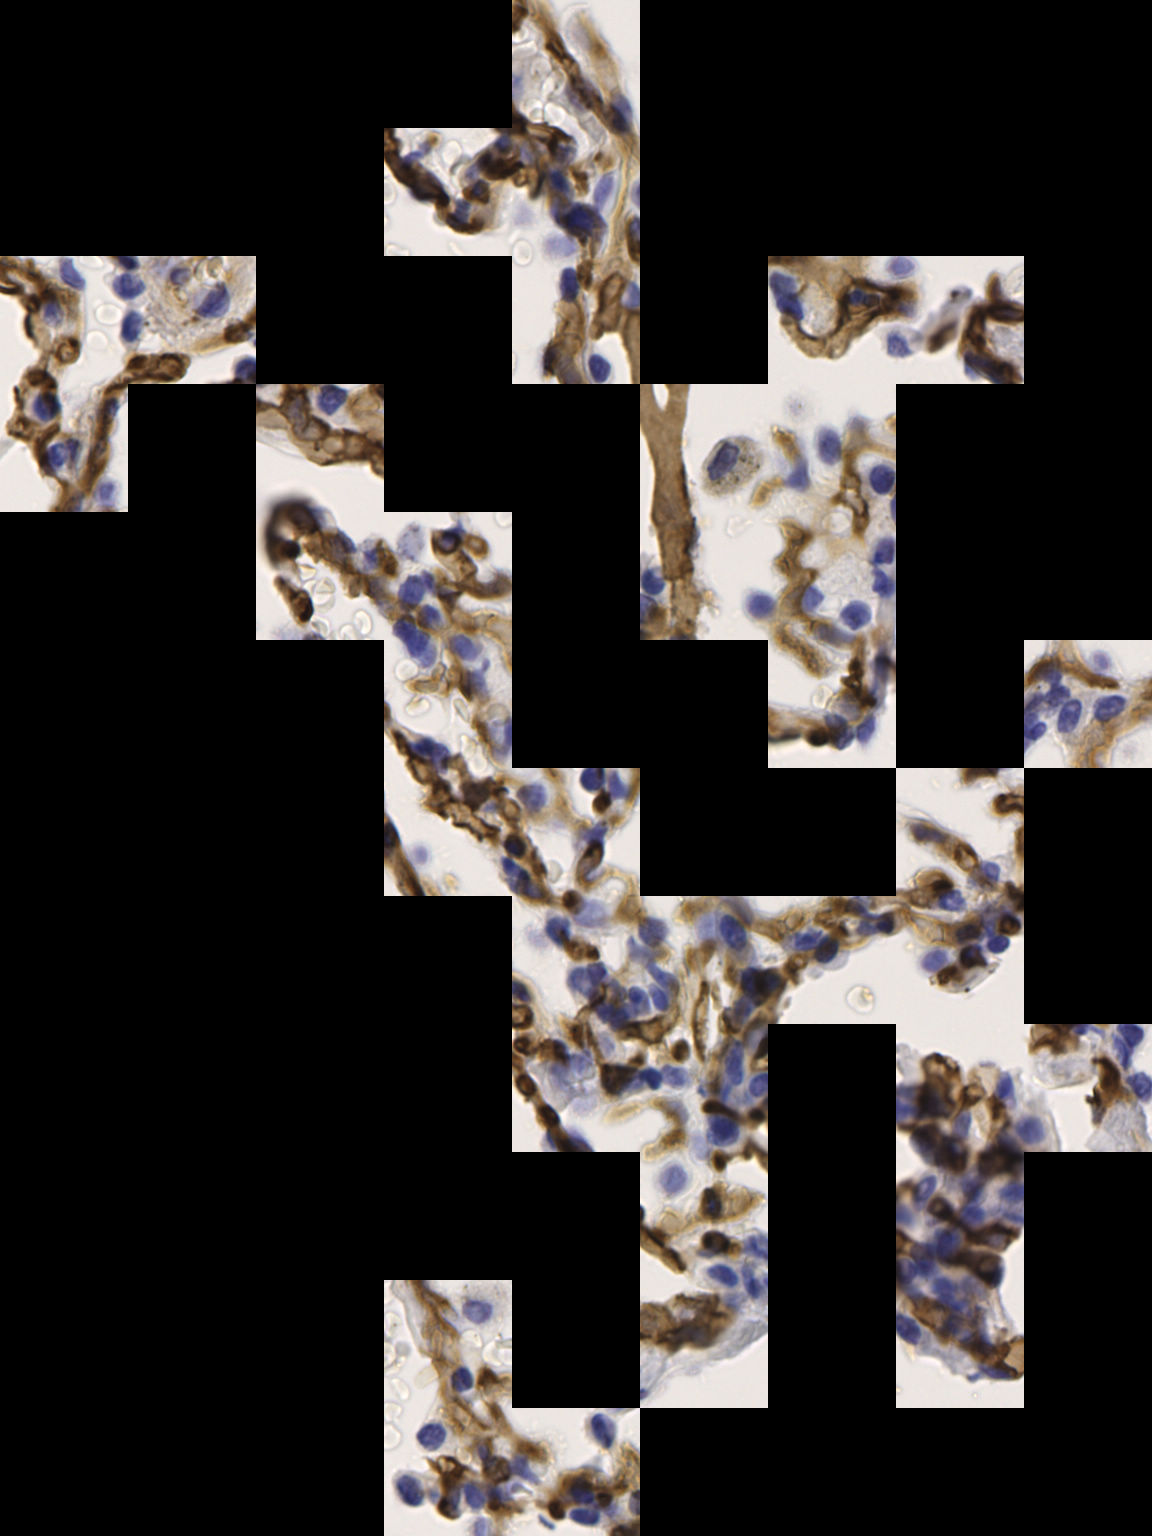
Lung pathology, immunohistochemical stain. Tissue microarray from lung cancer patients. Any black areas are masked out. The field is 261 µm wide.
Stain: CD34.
This field shows alveoli.